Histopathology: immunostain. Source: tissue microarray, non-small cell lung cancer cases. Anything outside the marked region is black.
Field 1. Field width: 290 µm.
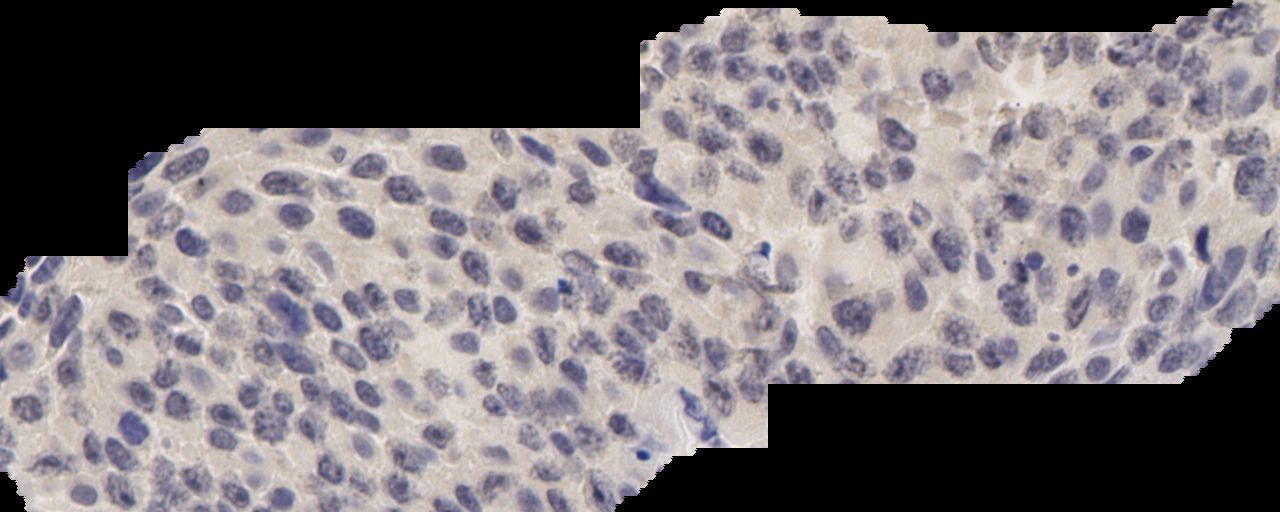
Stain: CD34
Tissue: tumor
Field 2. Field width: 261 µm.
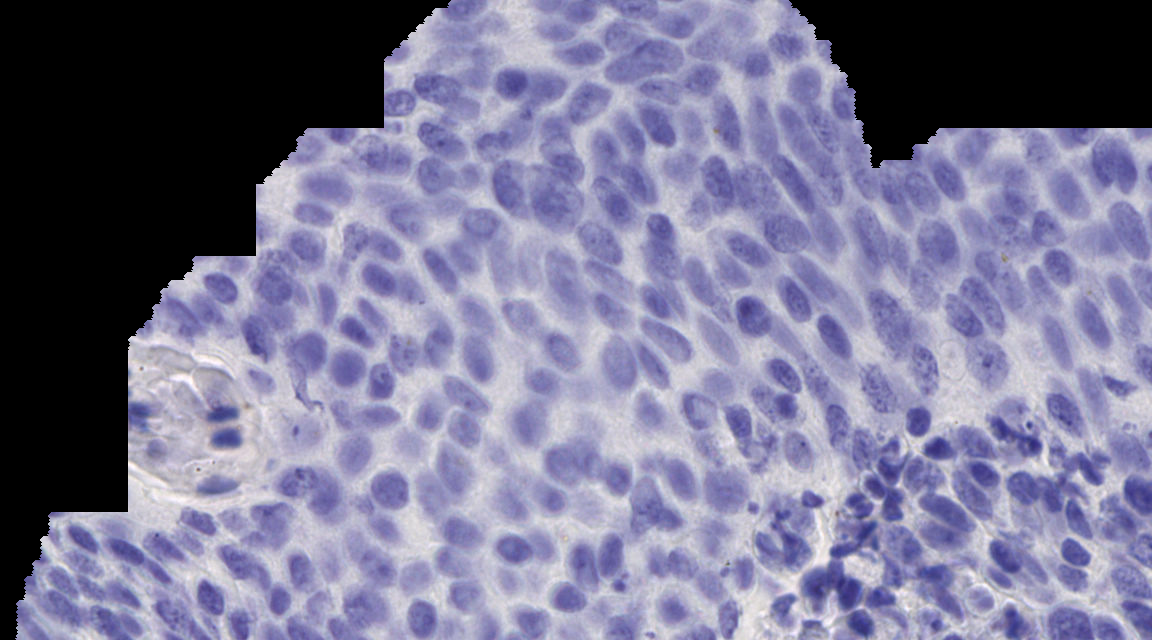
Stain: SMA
Tissue: tumor
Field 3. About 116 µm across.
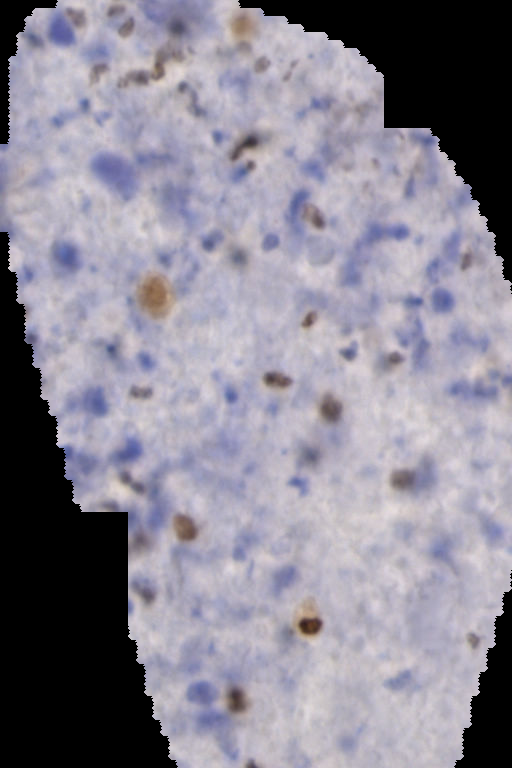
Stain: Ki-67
Tissue: necrosis
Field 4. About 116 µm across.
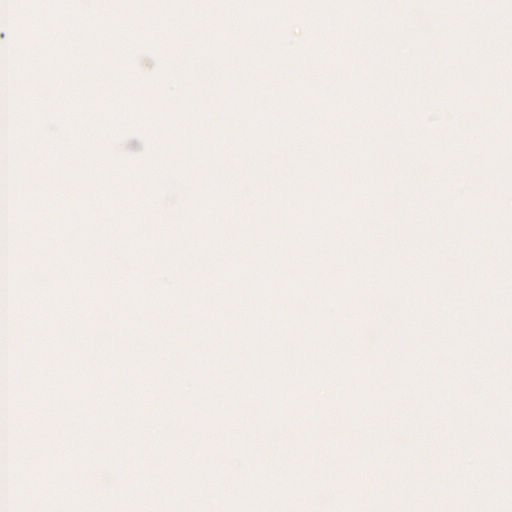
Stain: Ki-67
Tissue: background
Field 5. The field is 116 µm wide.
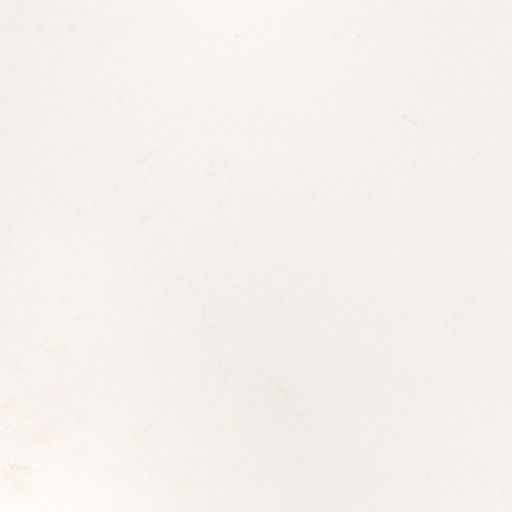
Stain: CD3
Tissue: background